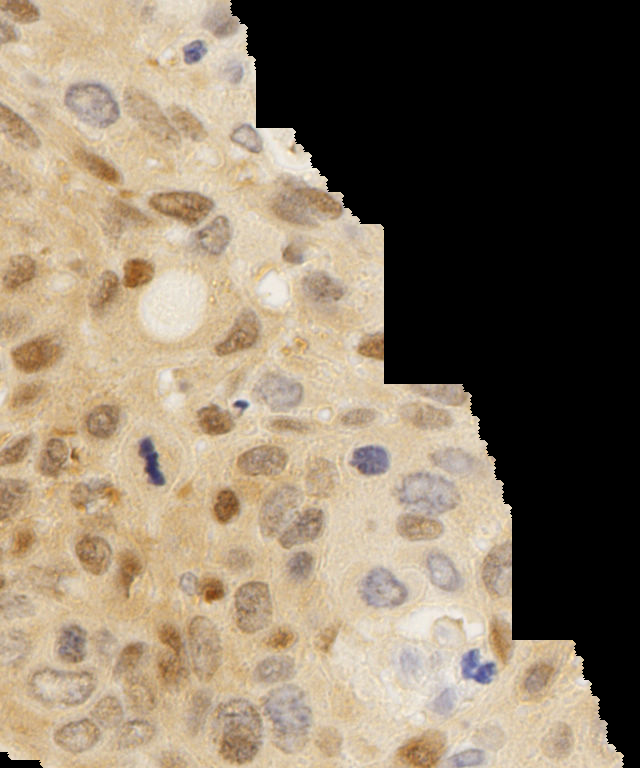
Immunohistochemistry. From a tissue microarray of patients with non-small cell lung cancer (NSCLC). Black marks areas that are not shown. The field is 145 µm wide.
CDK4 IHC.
Tumor cells.